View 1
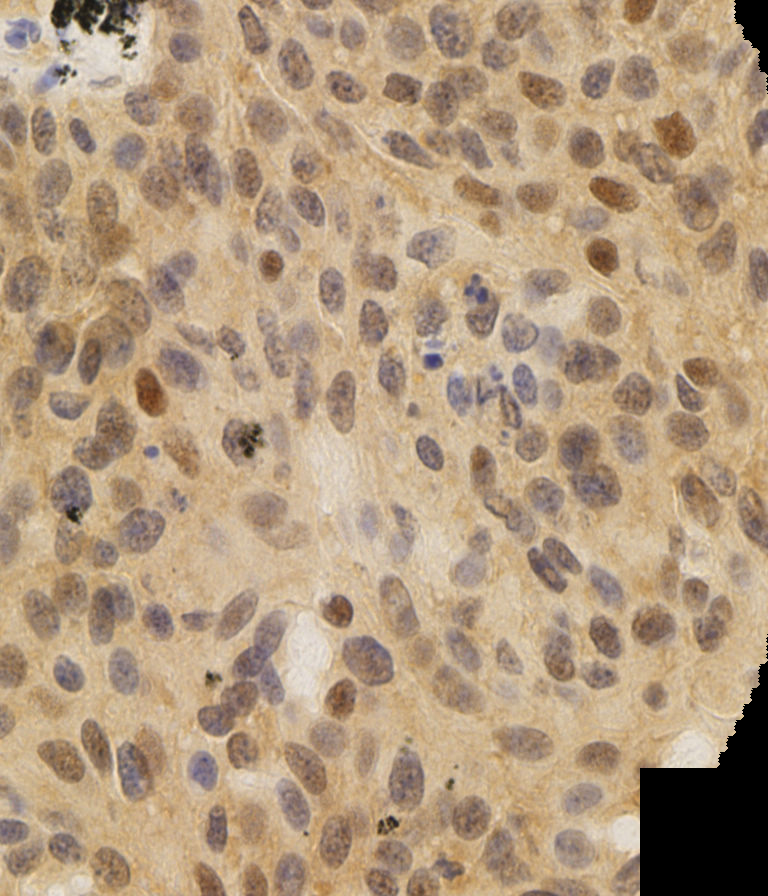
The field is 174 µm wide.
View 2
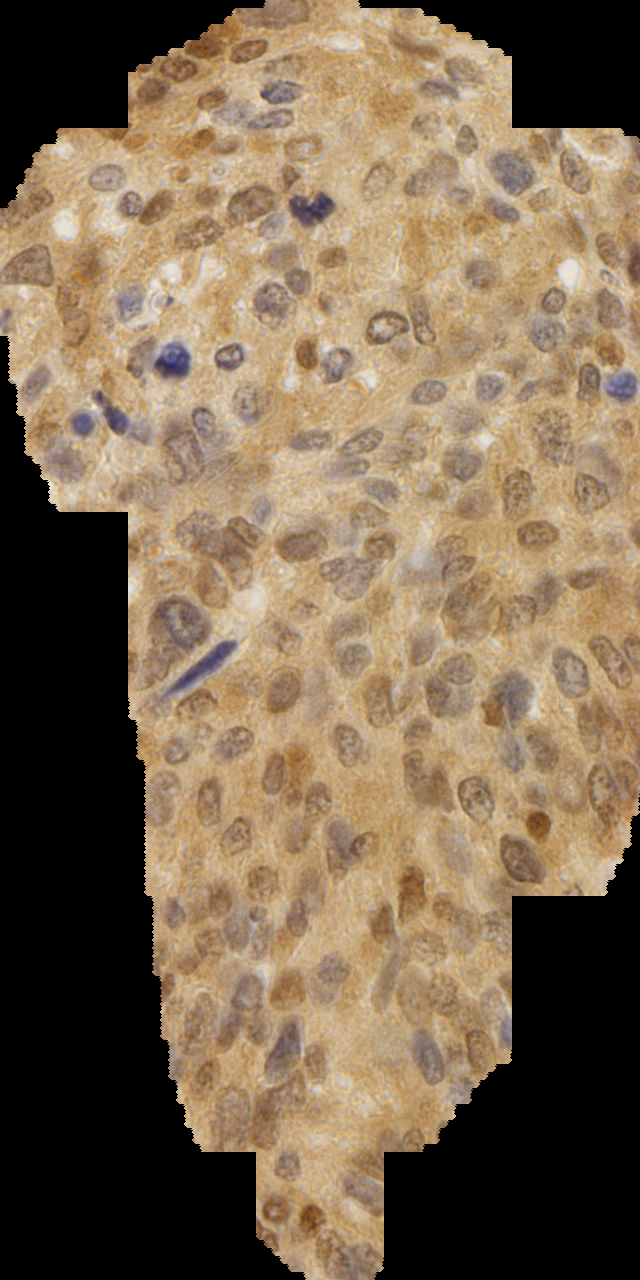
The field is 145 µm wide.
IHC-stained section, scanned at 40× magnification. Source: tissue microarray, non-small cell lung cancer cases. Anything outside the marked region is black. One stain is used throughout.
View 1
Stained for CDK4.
Tissue type: tumor cells.
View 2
This field shows tumor cells.